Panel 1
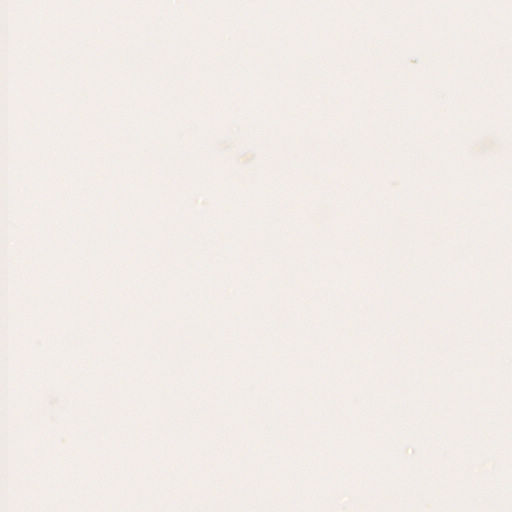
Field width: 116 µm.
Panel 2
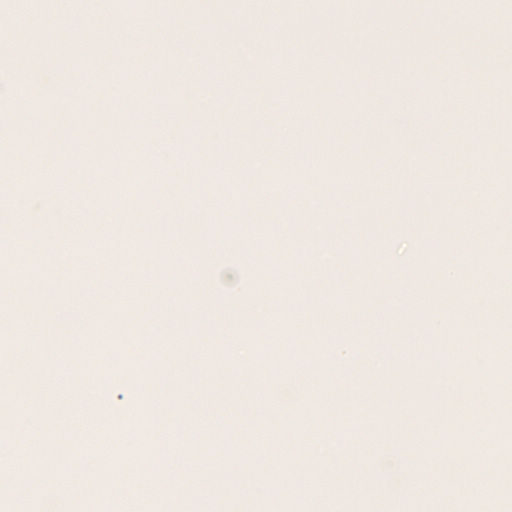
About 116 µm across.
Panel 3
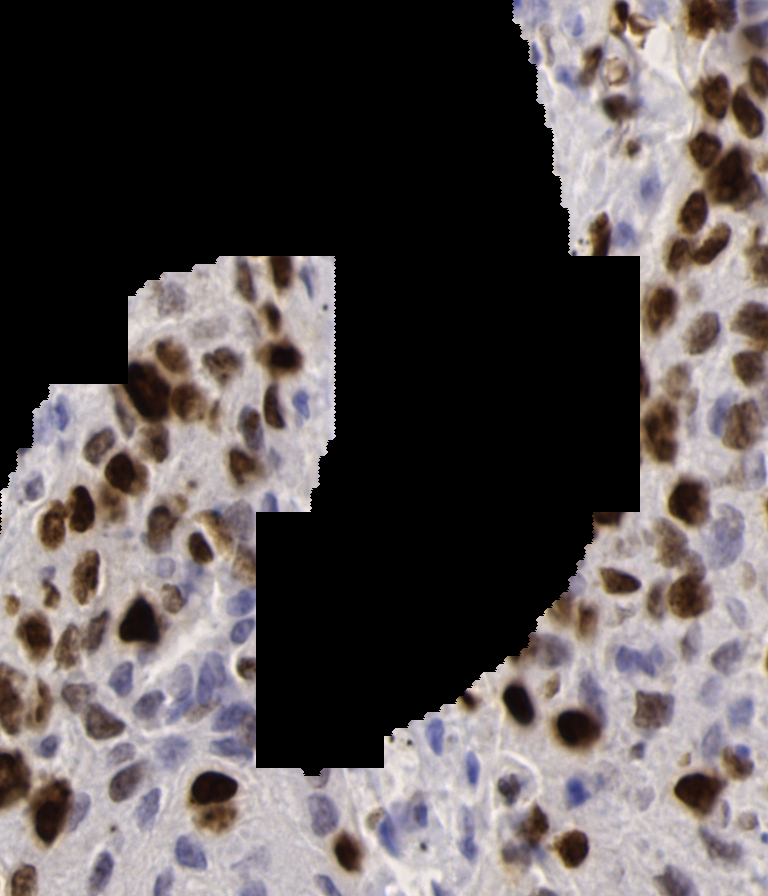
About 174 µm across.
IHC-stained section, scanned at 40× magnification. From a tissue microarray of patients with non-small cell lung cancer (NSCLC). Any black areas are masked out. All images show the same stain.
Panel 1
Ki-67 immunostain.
Tissue type: background.
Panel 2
Labeled "background".
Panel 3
Tumor.